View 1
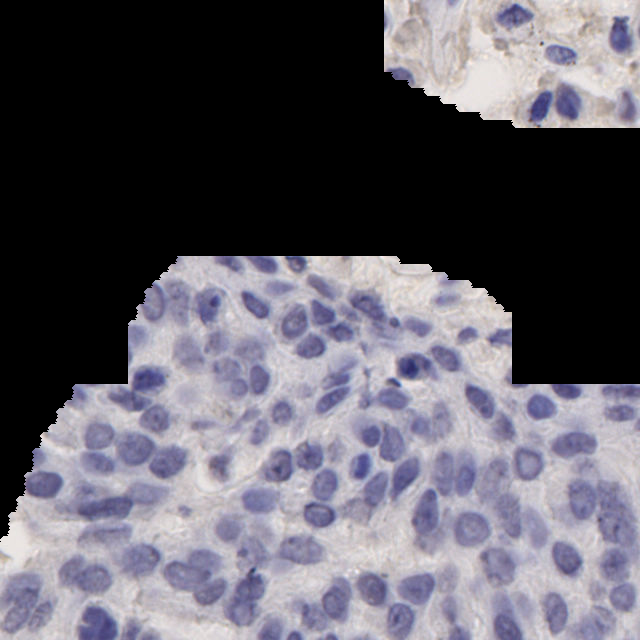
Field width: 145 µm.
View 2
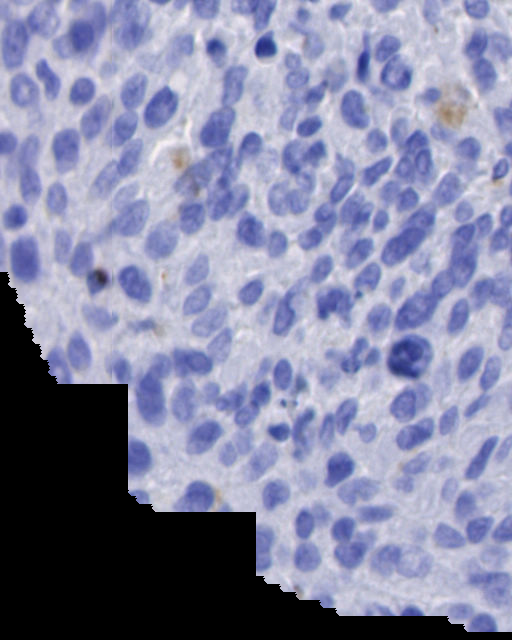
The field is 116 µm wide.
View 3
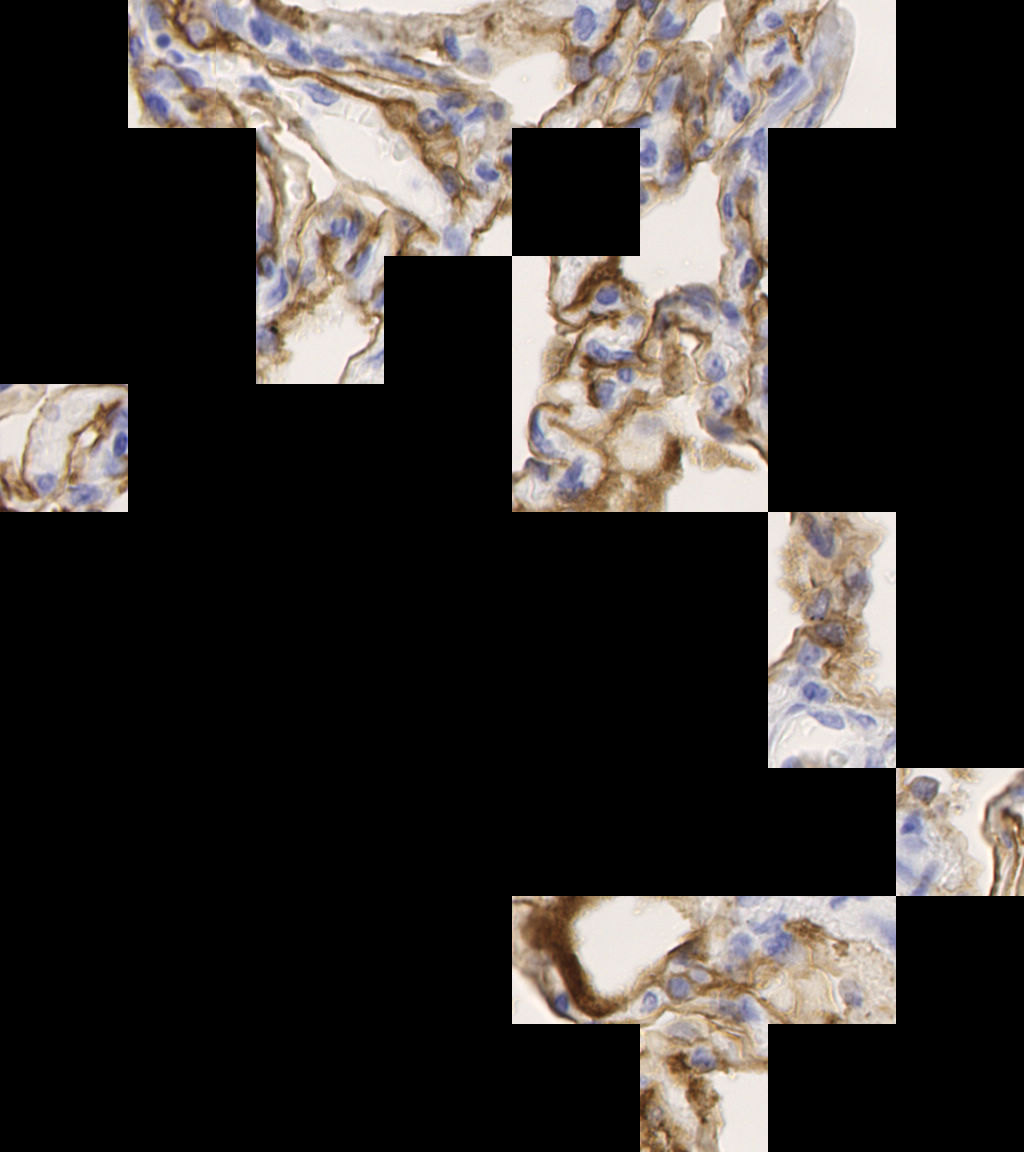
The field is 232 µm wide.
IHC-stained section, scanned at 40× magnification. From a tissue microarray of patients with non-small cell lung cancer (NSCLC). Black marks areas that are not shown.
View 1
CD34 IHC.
Tumor tissue.
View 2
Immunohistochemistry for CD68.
Tumor tissue.
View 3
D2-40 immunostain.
Alveolar tissue.